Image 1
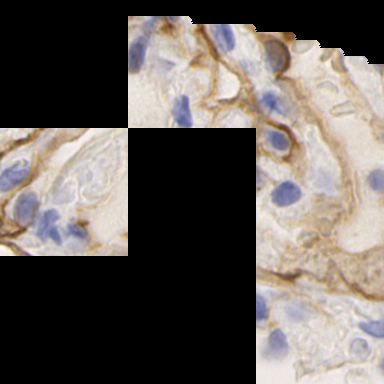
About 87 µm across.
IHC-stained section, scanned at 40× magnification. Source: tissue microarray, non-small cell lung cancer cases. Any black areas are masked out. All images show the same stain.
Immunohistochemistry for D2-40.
{"tissue": "alveoli"}
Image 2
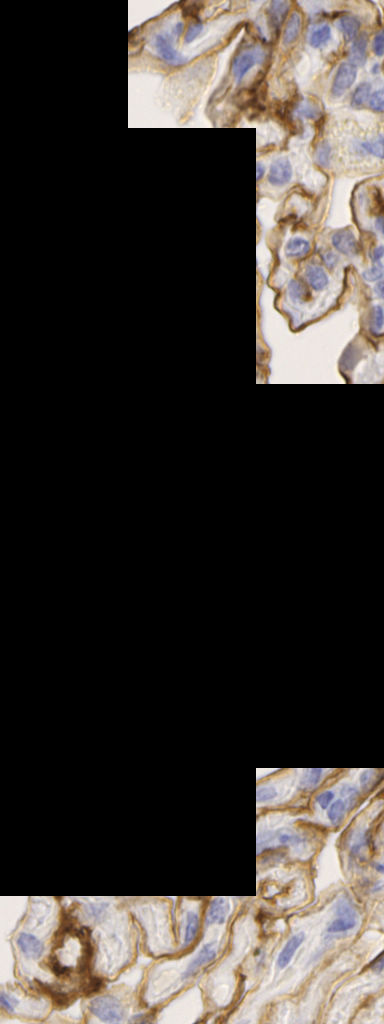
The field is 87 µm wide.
{"tissue": "alveoli"}